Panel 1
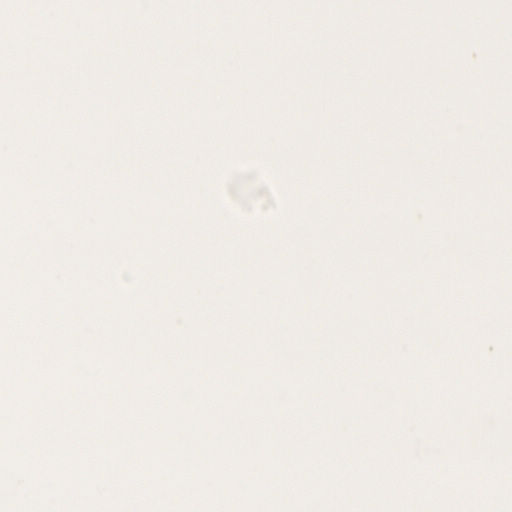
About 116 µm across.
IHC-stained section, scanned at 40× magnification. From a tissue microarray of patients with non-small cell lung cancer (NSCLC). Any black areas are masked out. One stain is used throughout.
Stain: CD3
Tissue: background
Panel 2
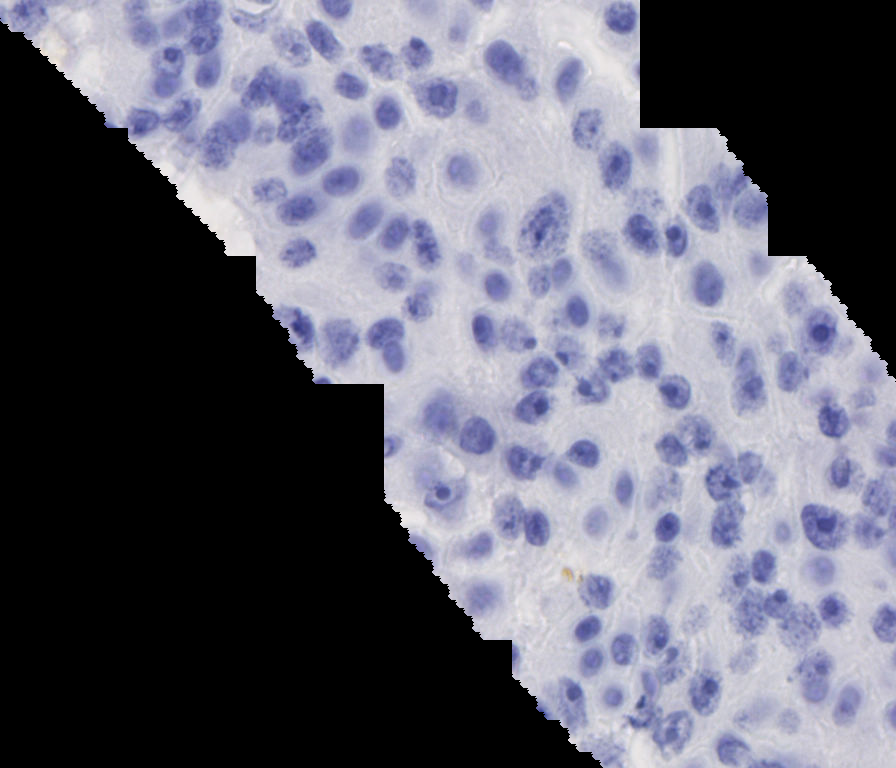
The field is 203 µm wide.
Tissue: tumor